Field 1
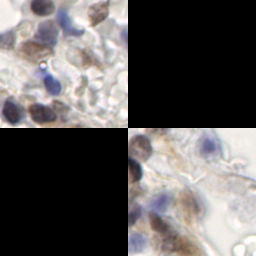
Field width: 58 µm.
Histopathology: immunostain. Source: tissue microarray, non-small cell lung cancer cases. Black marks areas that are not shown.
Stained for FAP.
{"tissue": "alveoli"}
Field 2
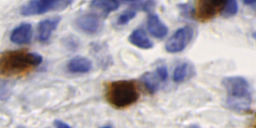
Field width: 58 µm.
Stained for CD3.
{"tissue": "alveoli"}
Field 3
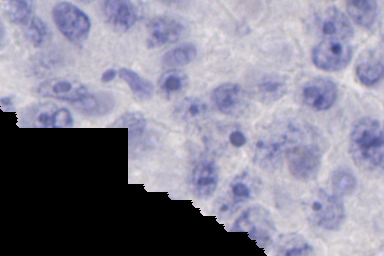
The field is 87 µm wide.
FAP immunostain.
{"tissue": "tumor"}
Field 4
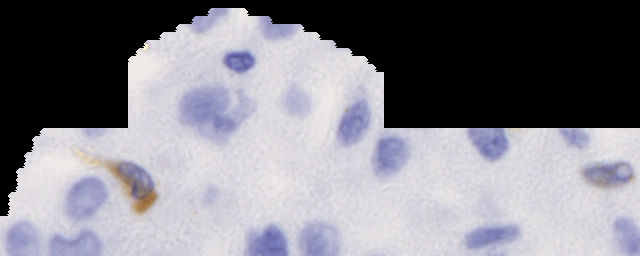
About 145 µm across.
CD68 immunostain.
{"tissue": "tumor"}